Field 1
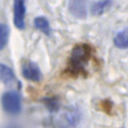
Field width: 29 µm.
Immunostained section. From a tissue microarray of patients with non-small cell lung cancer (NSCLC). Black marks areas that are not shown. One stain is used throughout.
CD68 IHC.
The region was marked as alveoli.
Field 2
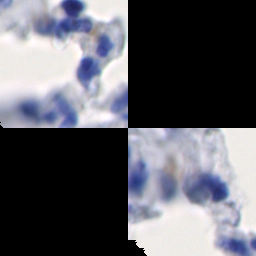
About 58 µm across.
This field shows alveoli.